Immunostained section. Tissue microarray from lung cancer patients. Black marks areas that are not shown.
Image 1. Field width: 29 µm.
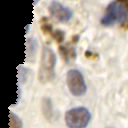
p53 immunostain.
Alveoli.
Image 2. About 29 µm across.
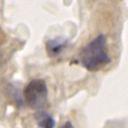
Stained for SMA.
Tissue type: alveoli.